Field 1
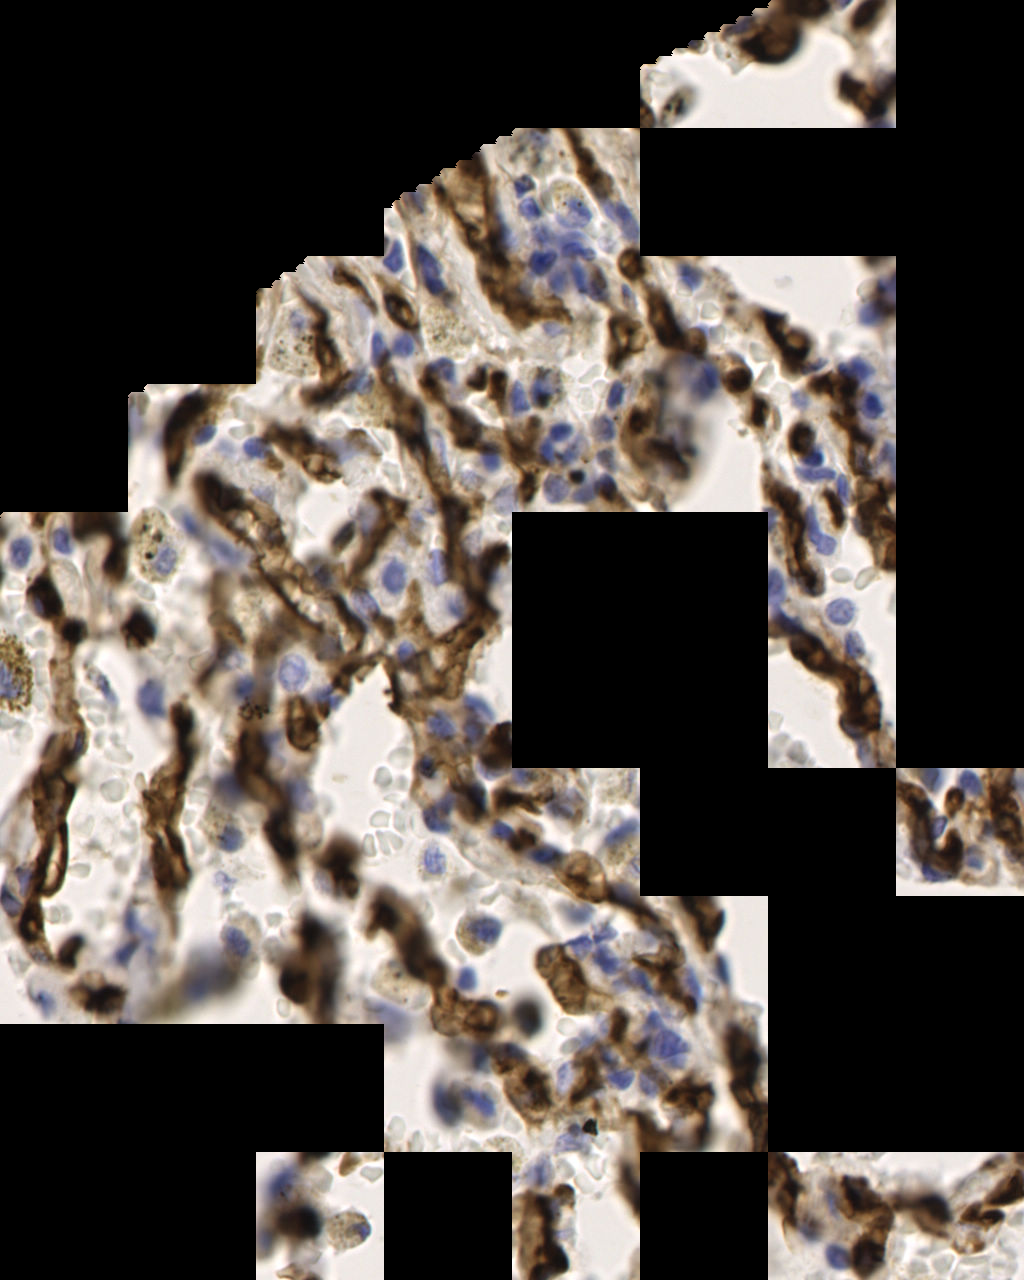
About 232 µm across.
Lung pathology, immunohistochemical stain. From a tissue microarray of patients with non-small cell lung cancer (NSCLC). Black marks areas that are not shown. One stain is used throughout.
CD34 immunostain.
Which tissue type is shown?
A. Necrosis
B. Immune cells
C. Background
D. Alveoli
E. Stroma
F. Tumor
D. Alveoli
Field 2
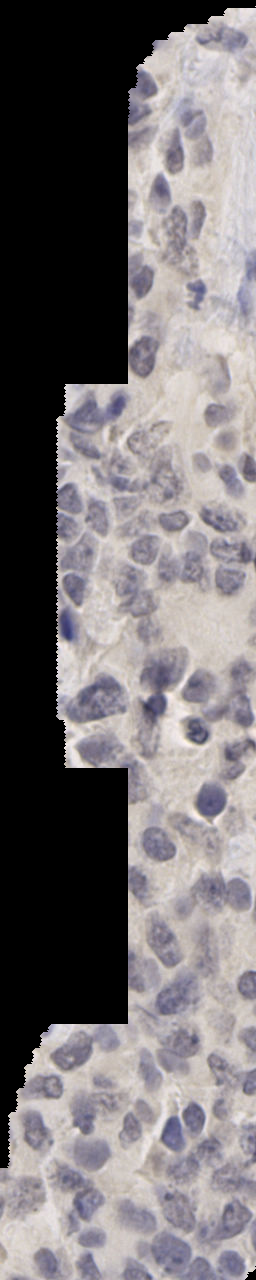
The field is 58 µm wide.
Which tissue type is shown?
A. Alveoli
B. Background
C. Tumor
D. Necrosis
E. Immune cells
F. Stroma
C. Tumor